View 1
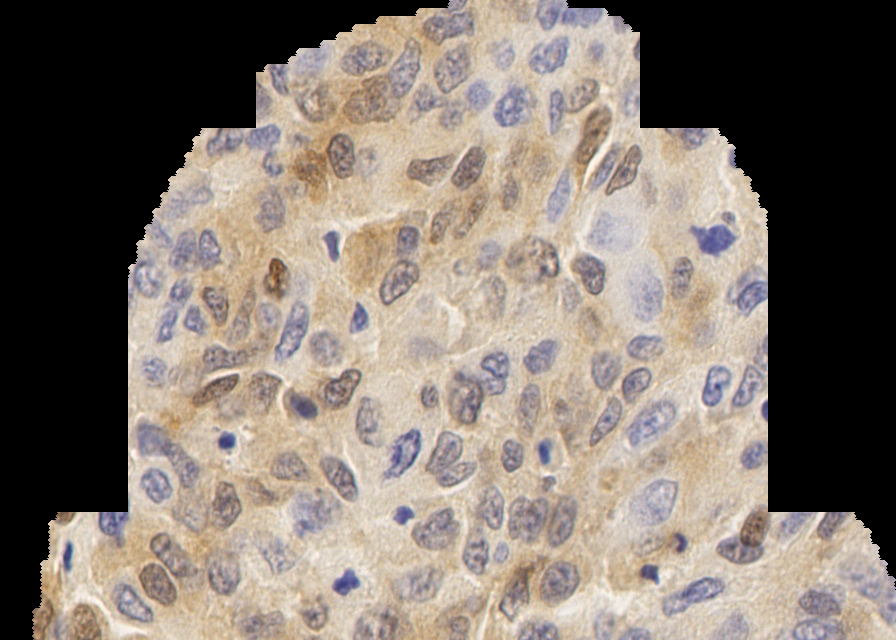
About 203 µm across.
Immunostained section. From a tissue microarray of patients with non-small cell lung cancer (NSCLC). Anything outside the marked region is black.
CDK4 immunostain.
Tissue type: tumor.
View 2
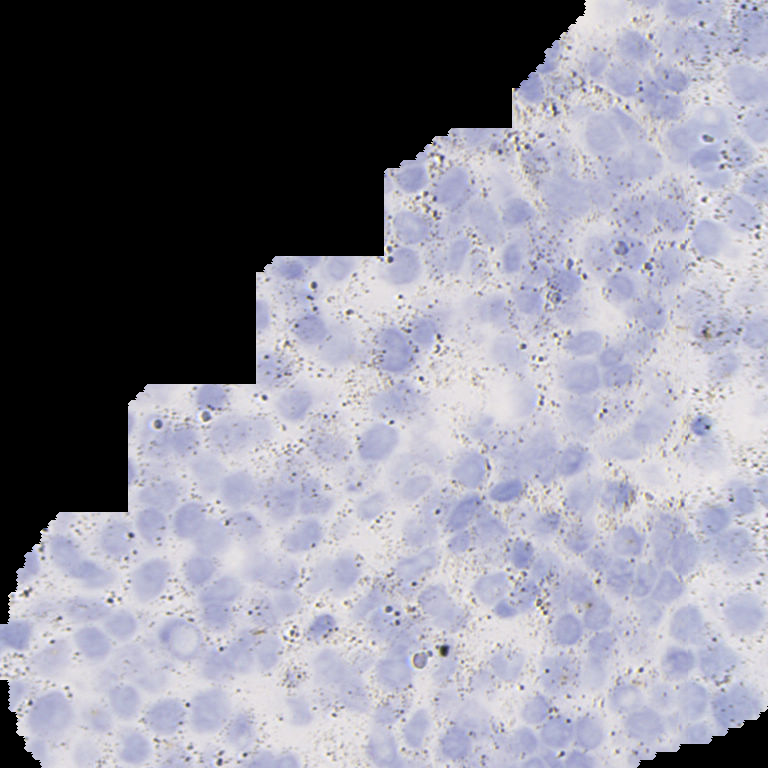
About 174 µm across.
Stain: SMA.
Tumor.
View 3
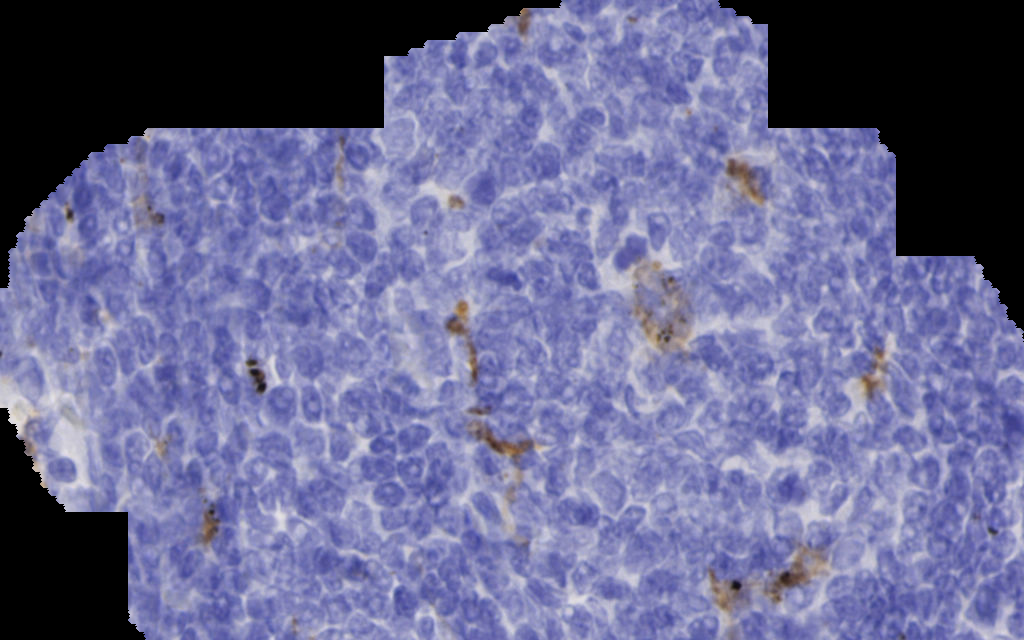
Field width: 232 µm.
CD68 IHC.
Predominantly immune cells.
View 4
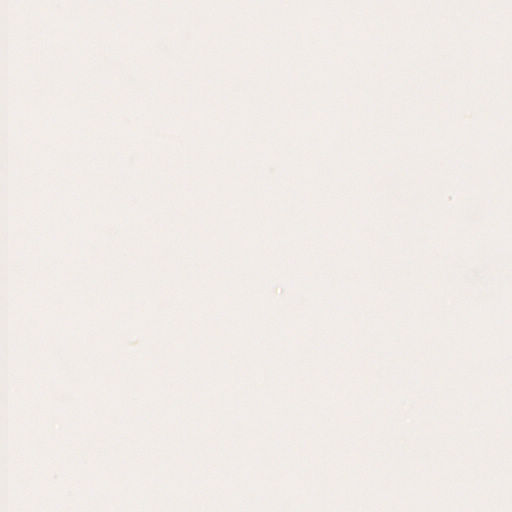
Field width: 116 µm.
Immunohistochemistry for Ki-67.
Tissue type: background.